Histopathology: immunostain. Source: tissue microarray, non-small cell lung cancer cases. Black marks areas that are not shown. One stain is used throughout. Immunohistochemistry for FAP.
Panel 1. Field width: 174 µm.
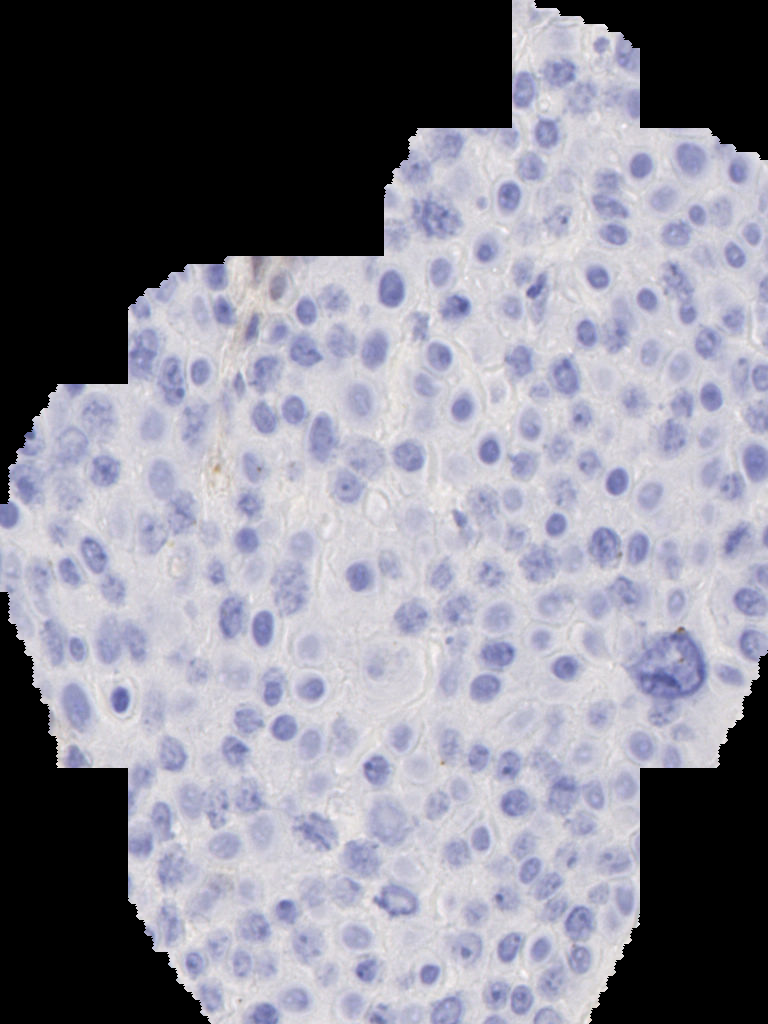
Tissue: tumor
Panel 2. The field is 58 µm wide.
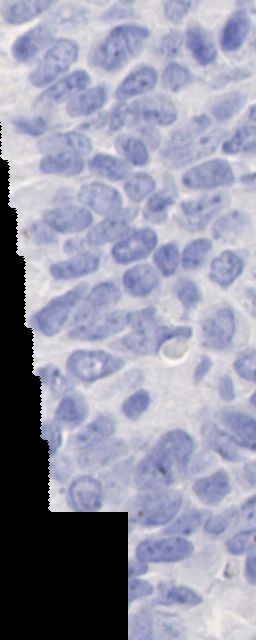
Tissue: tumor
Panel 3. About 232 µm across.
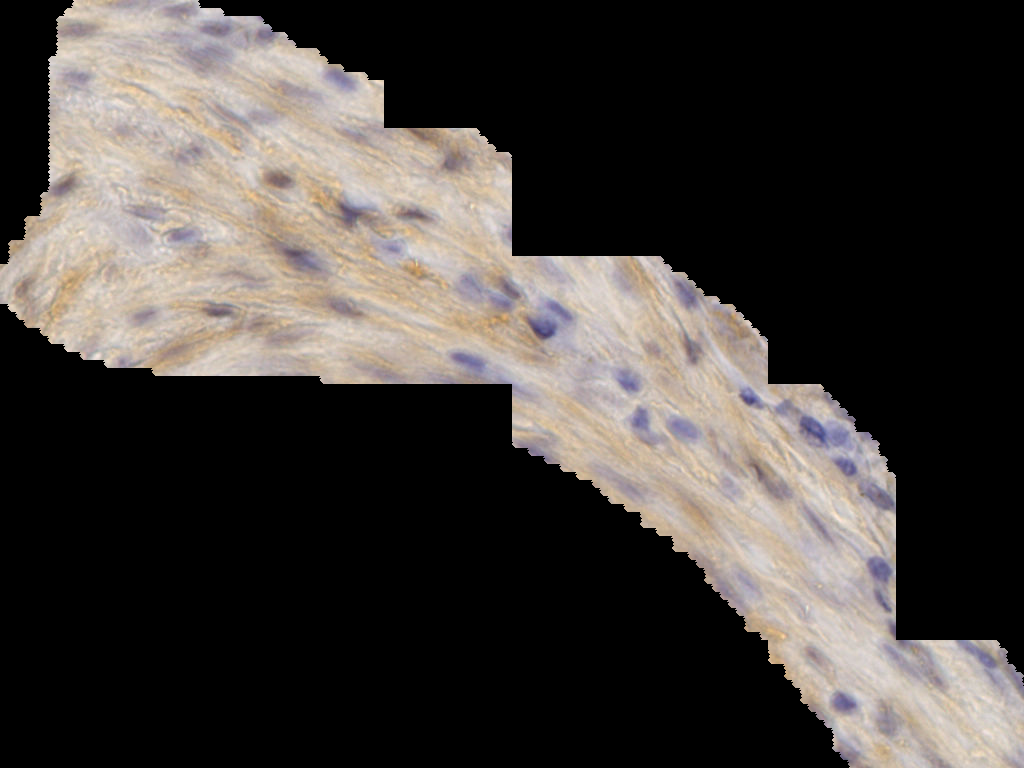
Tissue: stroma